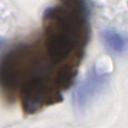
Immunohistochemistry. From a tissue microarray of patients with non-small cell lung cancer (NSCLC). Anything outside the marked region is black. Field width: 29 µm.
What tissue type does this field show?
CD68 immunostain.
Alveolar tissue.